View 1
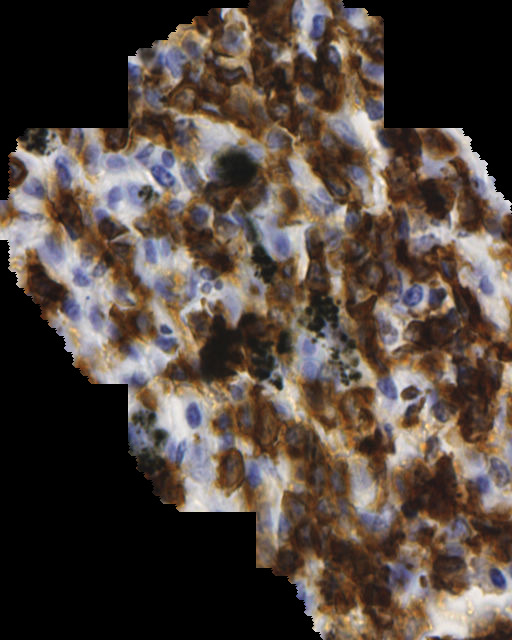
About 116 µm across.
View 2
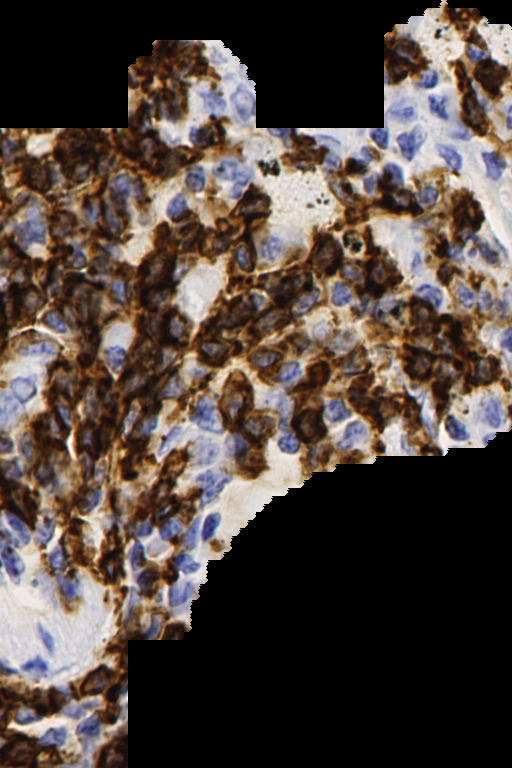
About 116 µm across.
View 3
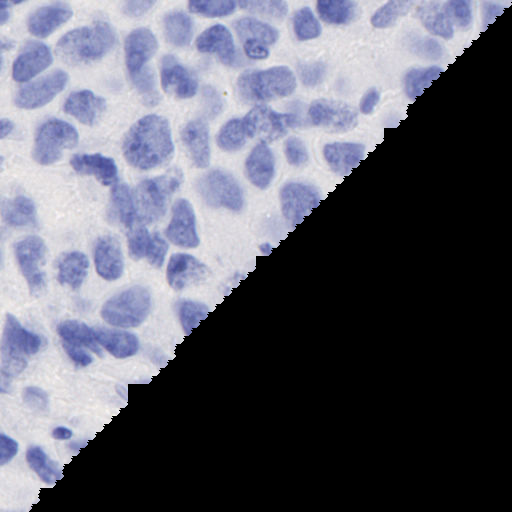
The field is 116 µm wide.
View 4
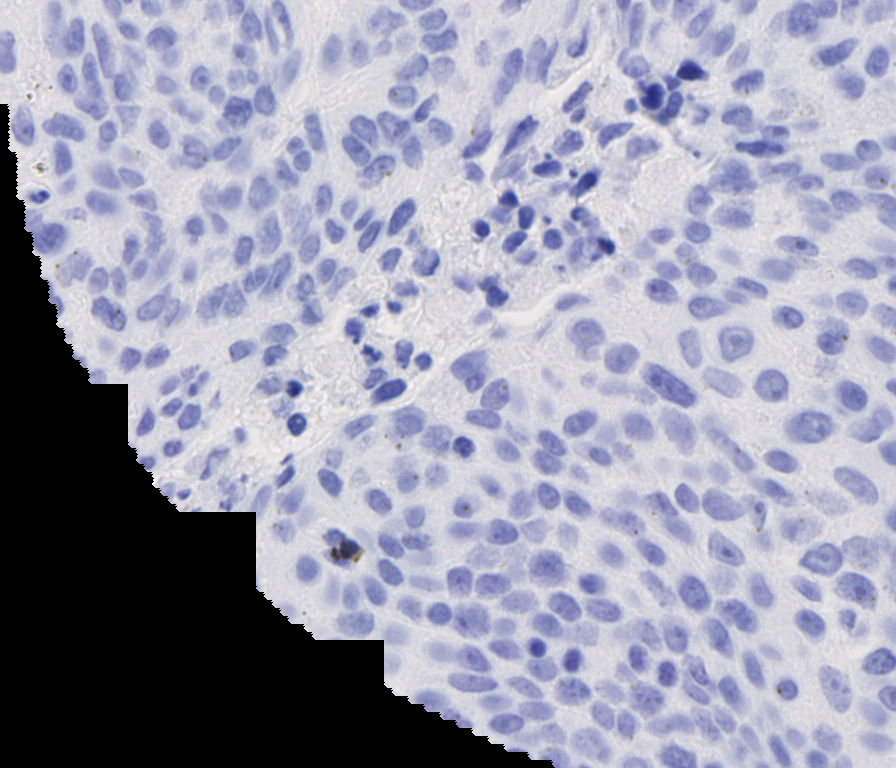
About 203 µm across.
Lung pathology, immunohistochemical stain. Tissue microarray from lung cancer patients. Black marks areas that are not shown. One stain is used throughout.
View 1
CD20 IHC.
Predominantly immune cells.
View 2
Tissue type: immune cells.
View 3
The field consists mainly of tumor tissue.
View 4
The region was marked as tumor tissue.